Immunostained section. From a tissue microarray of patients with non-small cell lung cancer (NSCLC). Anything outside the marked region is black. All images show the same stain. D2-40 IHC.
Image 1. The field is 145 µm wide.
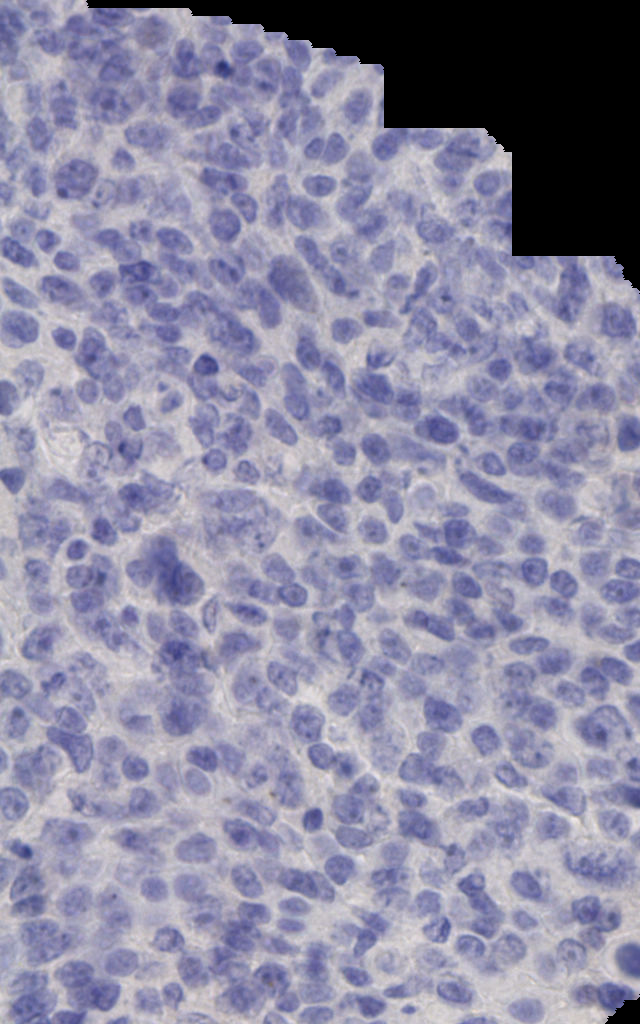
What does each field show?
Tumor tissue.
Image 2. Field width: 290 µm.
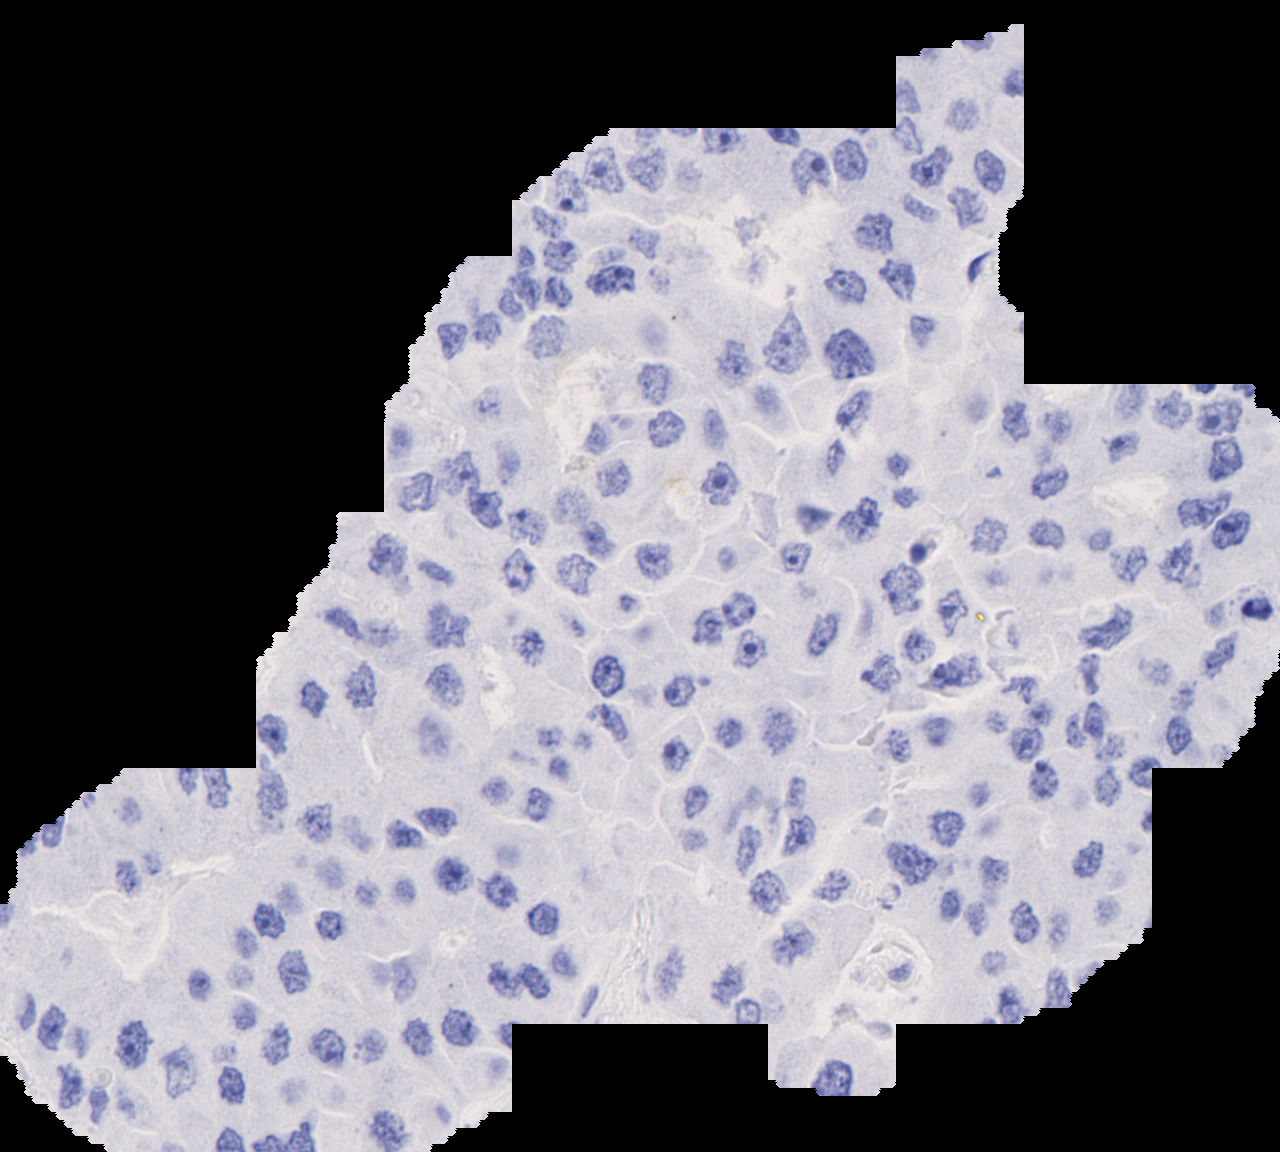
Tumor tissue.